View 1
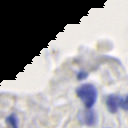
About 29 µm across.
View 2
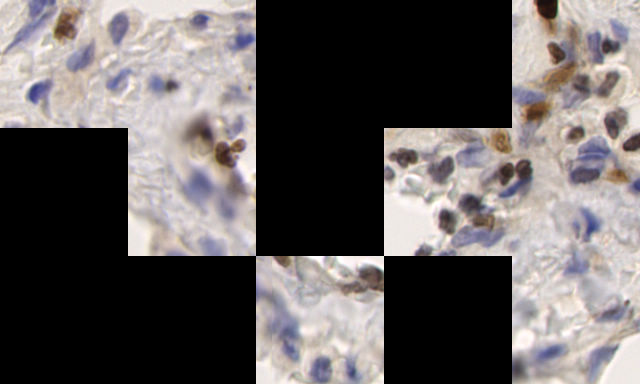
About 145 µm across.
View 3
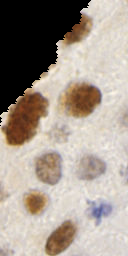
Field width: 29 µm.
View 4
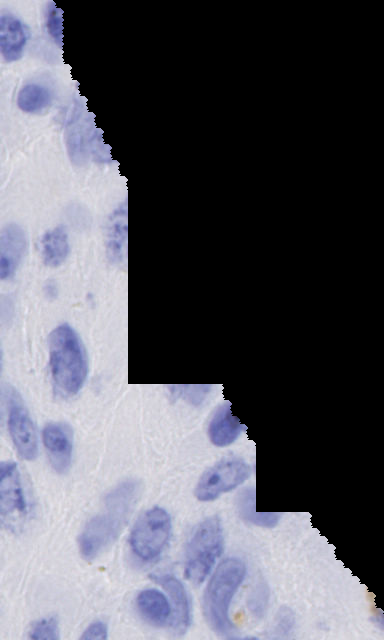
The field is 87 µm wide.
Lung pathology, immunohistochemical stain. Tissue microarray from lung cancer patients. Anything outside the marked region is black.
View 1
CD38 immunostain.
Predominantly alveolar tissue.
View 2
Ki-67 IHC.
The region was marked as alveolar tissue.
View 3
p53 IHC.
Predominantly tumor.
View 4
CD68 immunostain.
Tumor.